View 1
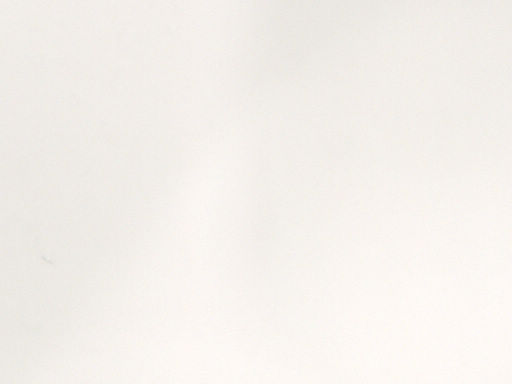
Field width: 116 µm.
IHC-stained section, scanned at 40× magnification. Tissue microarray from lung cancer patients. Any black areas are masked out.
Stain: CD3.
Background.
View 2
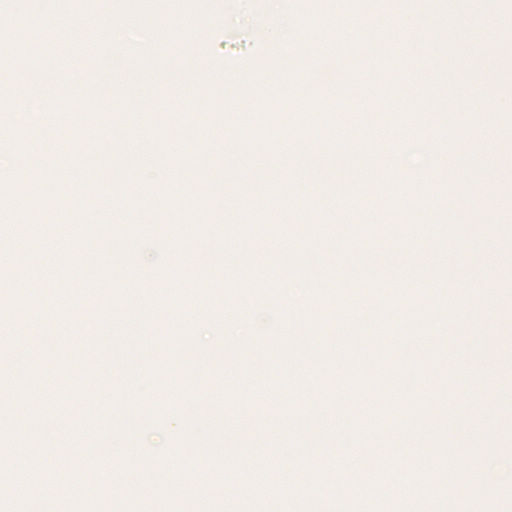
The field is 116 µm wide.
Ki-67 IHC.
Tissue type: background.